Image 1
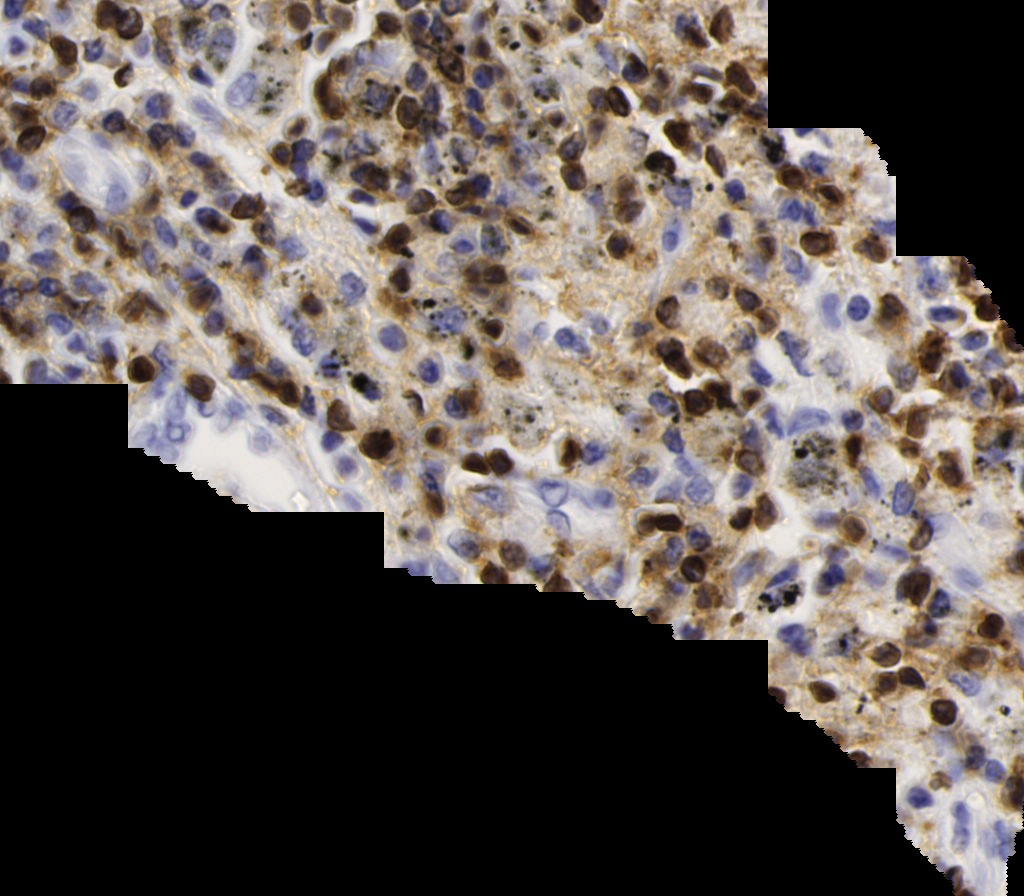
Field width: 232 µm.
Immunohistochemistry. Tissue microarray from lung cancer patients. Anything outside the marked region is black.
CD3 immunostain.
Immune cells.
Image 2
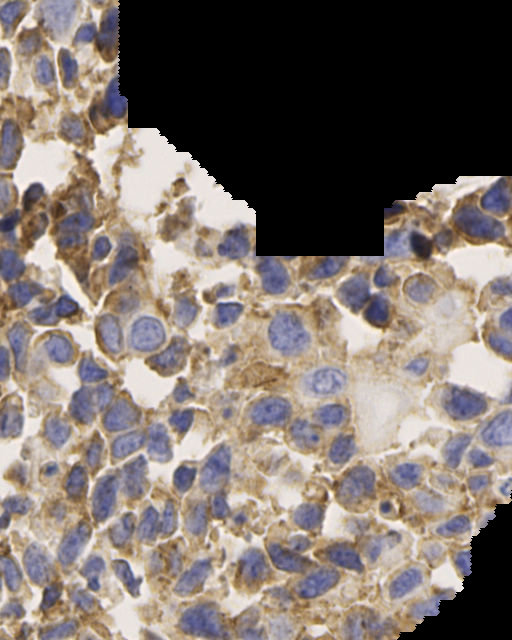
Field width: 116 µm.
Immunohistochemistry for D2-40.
The field consists mainly of tumor.
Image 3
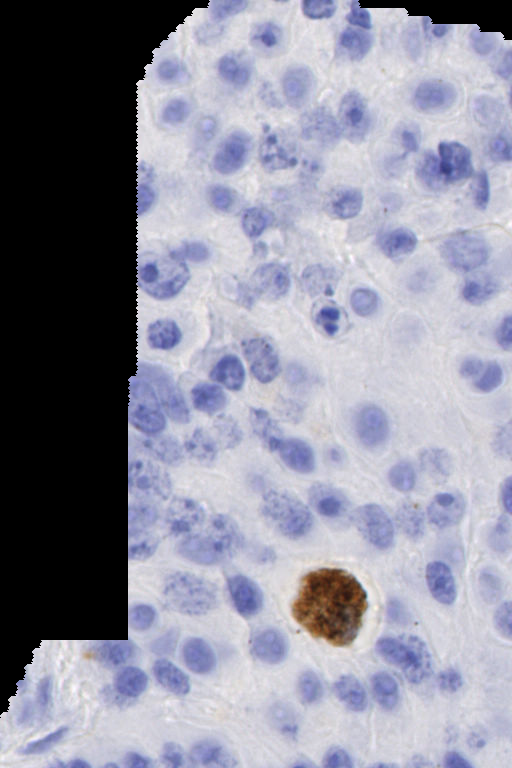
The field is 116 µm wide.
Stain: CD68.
Tumor.